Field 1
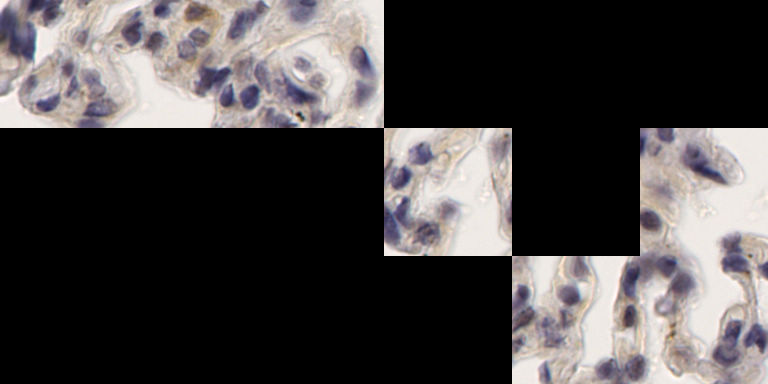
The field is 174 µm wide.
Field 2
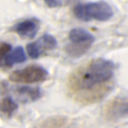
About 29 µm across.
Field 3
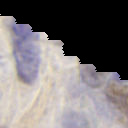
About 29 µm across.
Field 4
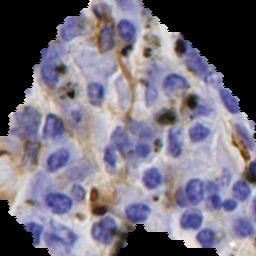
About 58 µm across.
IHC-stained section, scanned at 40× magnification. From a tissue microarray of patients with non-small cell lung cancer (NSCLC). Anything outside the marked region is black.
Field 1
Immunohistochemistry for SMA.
This field shows alveolar tissue.
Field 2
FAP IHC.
Alveolar tissue.
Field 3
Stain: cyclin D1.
Tissue type: tumor.
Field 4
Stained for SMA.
Predominantly immune cells.